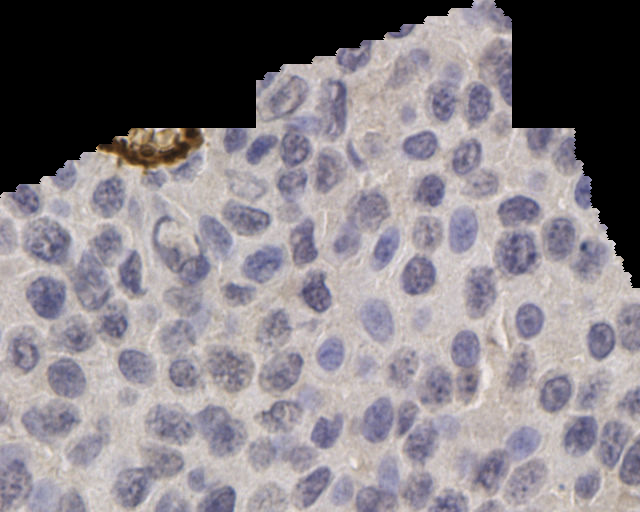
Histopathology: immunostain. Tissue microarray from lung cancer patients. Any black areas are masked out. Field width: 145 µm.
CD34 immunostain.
This field shows tumor tissue.